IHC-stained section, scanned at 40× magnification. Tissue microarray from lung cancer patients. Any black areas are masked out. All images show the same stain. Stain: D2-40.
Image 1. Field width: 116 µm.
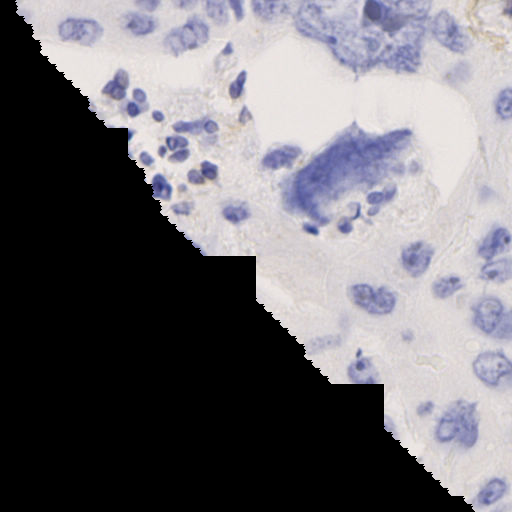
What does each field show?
Tumor cells.
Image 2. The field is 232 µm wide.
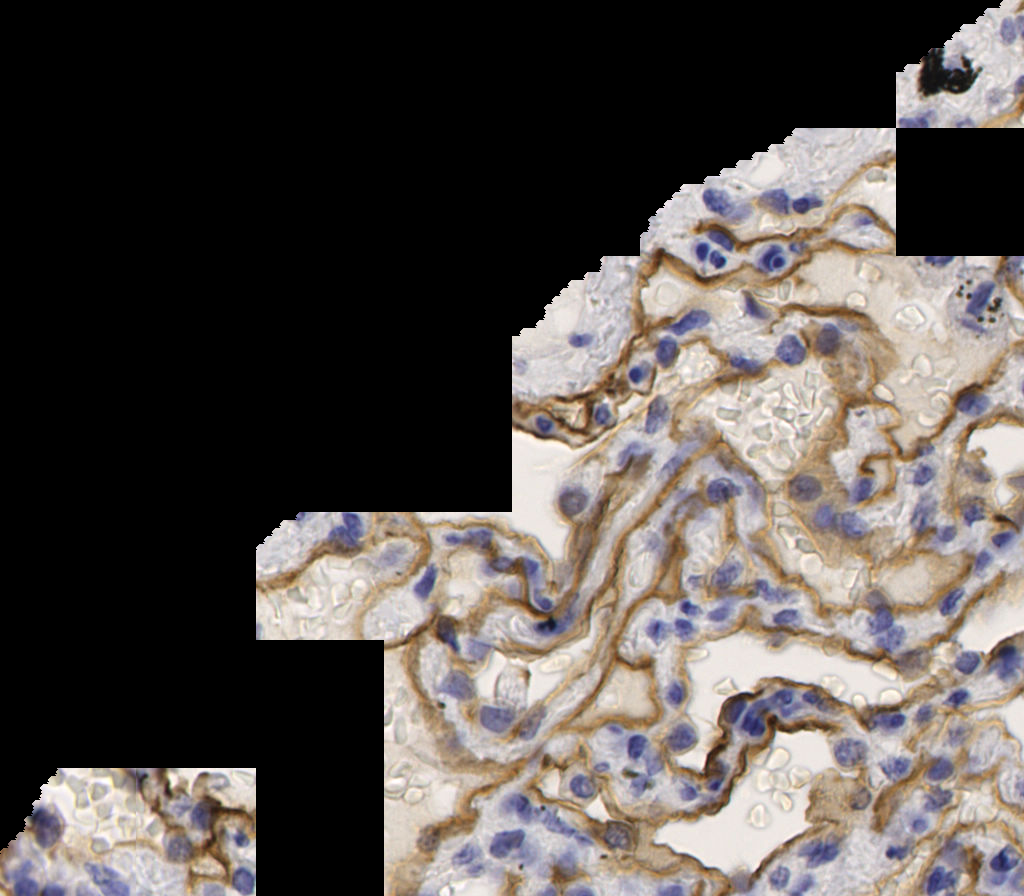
Alveoli.
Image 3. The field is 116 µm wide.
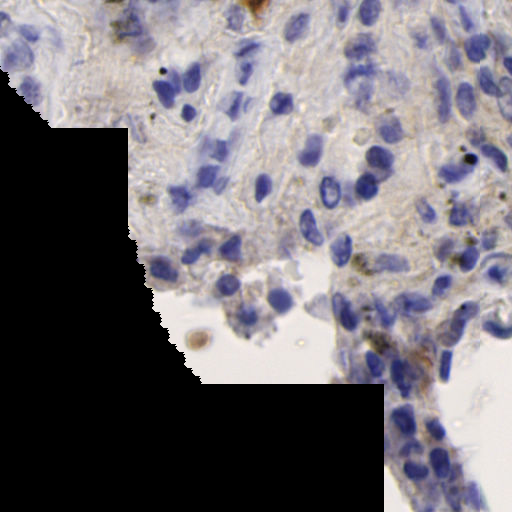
Alveoli.